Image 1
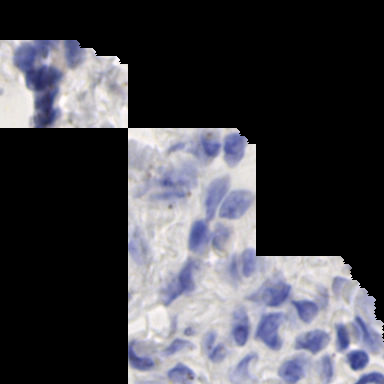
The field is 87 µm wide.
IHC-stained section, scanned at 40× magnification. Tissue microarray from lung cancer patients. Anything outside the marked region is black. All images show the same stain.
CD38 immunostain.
This field shows alveoli.
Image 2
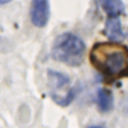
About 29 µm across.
The region was marked as alveoli.
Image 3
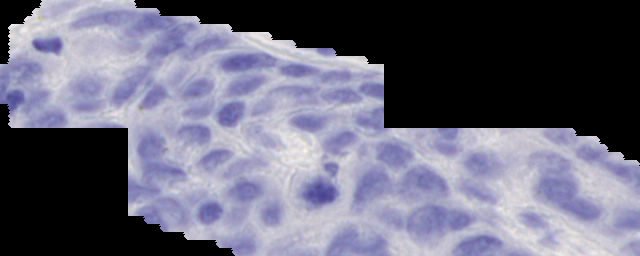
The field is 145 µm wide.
The field consists mainly of tumor tissue.
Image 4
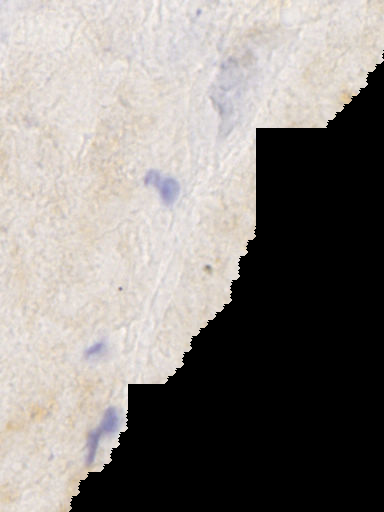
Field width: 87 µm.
Necrotic tissue.